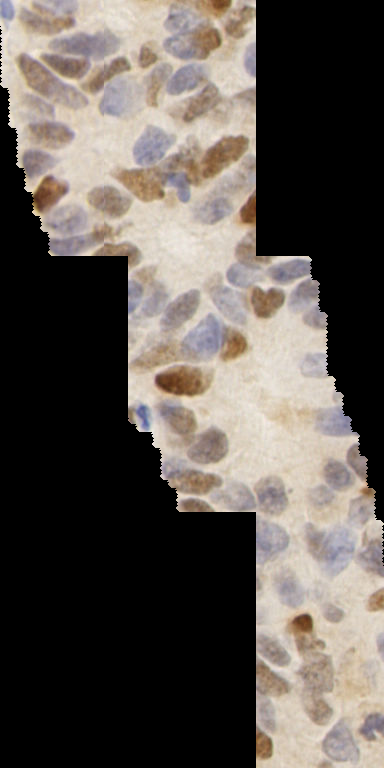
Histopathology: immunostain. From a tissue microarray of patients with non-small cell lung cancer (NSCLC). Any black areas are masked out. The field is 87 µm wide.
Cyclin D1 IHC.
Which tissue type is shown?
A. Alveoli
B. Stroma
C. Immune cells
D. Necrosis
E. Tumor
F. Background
E. Tumor